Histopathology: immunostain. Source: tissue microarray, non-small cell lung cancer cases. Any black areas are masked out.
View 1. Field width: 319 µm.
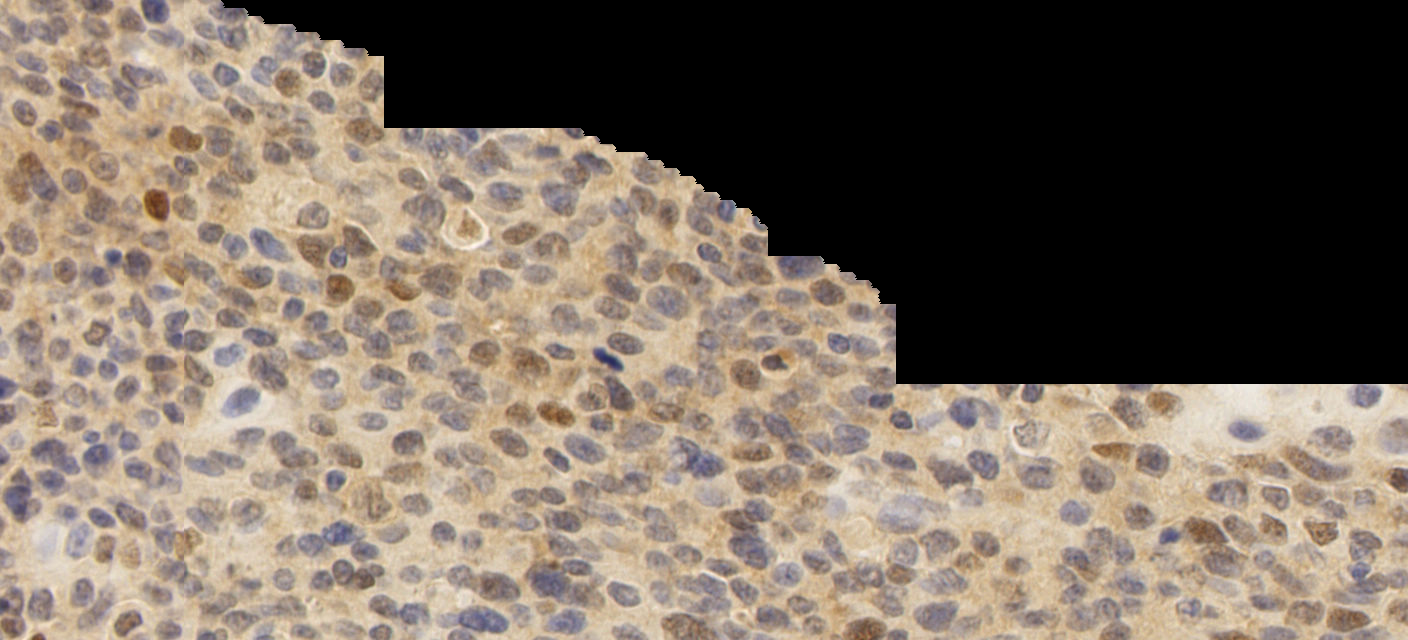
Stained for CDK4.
The region was marked as tumor.
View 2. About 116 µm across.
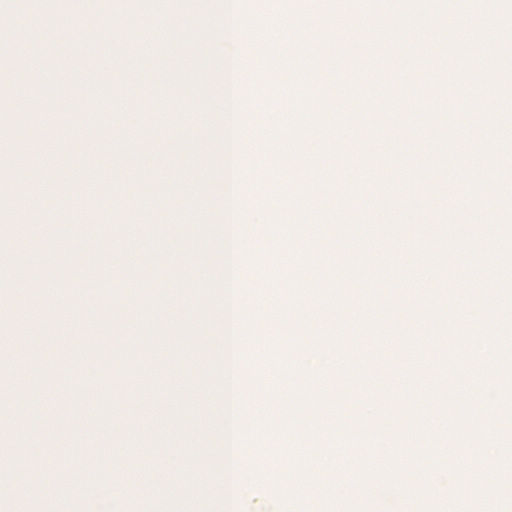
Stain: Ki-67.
Background.